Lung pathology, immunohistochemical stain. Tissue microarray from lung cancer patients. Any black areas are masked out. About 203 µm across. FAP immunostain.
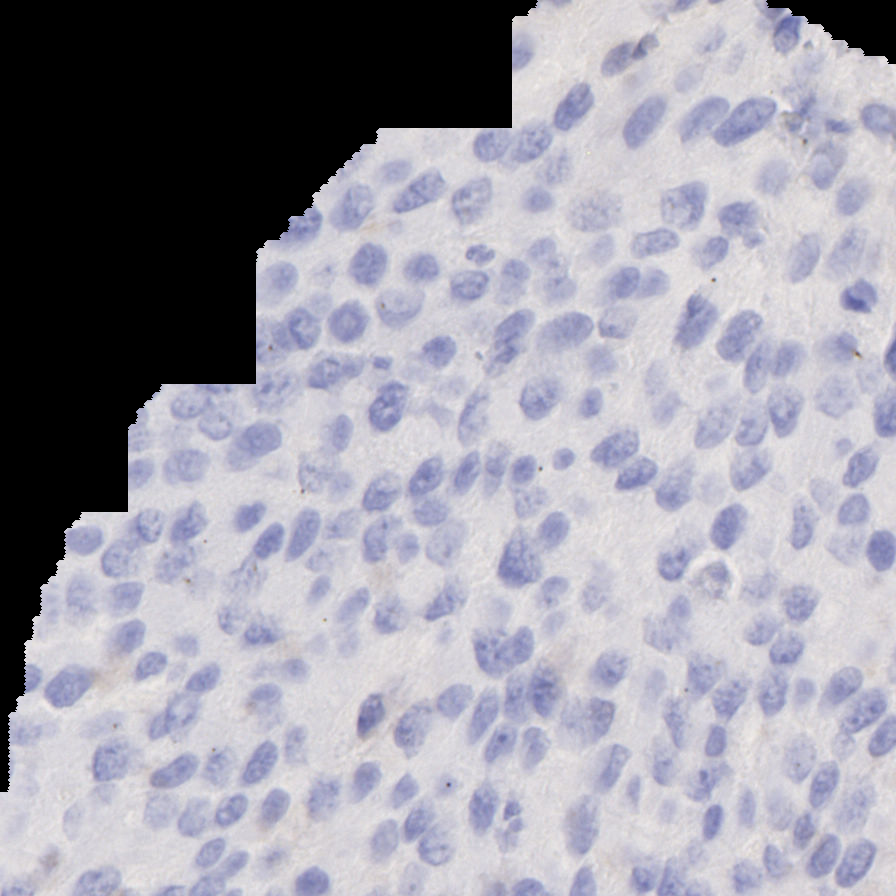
{"tissue": "tumor"}